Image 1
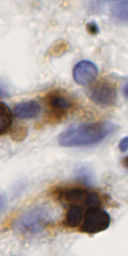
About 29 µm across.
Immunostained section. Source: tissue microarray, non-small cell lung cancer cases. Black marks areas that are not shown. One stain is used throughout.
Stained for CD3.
The region was marked as alveolar tissue.
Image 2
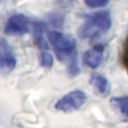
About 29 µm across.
The region was marked as alveolar tissue.